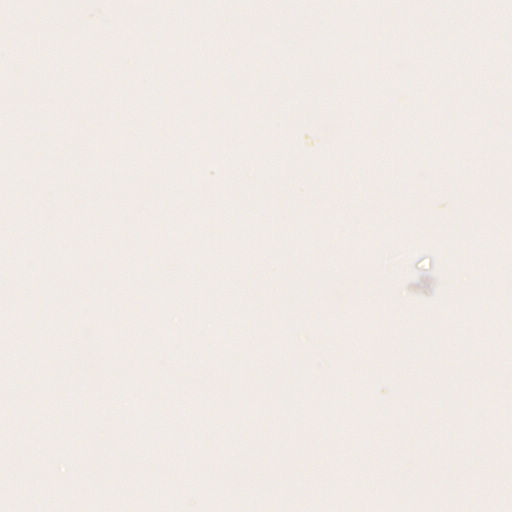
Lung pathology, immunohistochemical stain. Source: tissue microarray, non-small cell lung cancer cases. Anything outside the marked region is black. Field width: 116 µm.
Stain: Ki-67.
Tissue type: background.